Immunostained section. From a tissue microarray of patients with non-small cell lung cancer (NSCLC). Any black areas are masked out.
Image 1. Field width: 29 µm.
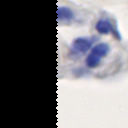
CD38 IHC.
Tissue type: alveolar tissue.
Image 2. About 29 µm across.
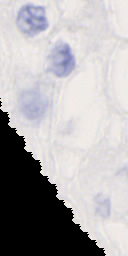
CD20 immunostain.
This field shows tumor tissue.